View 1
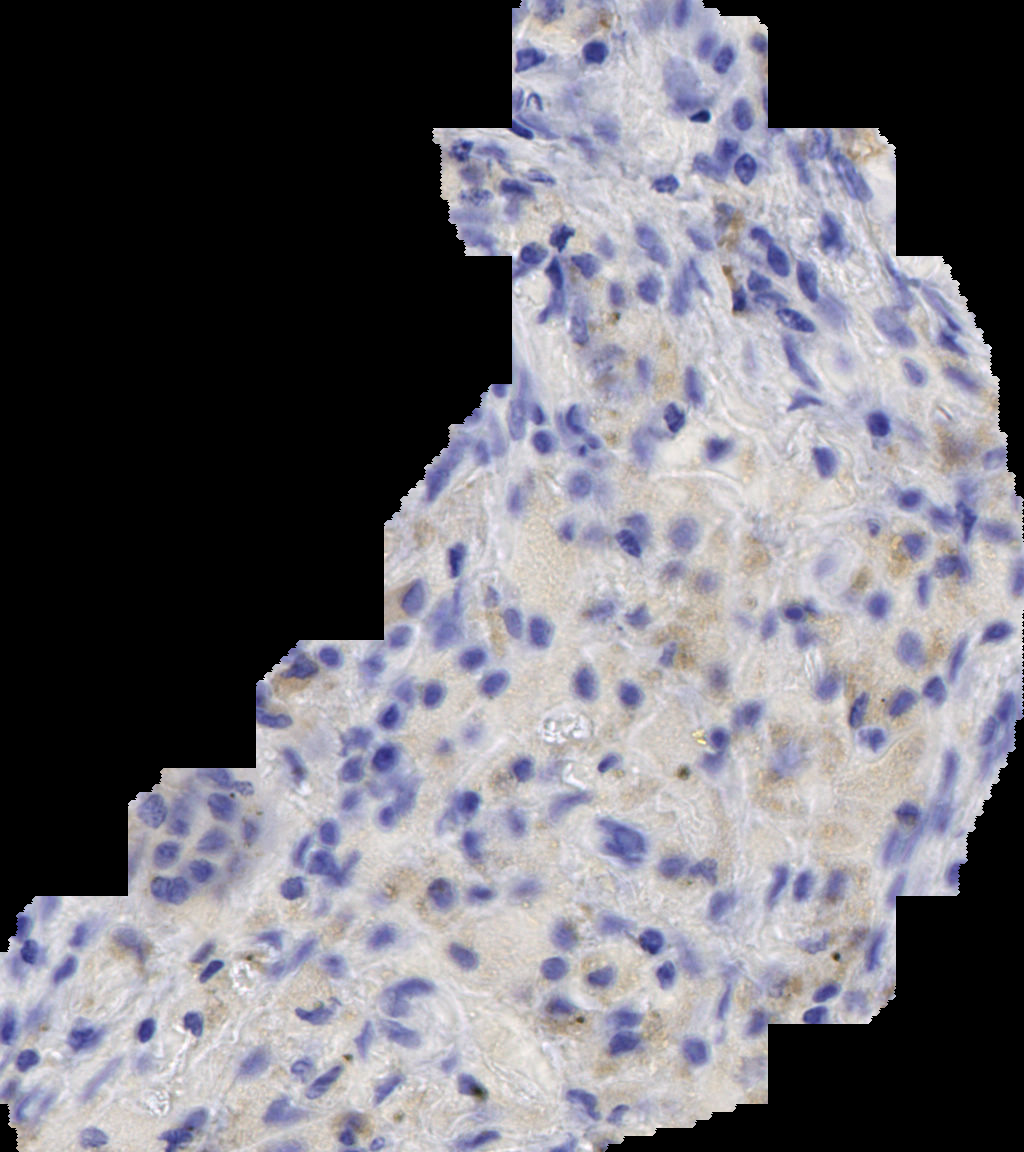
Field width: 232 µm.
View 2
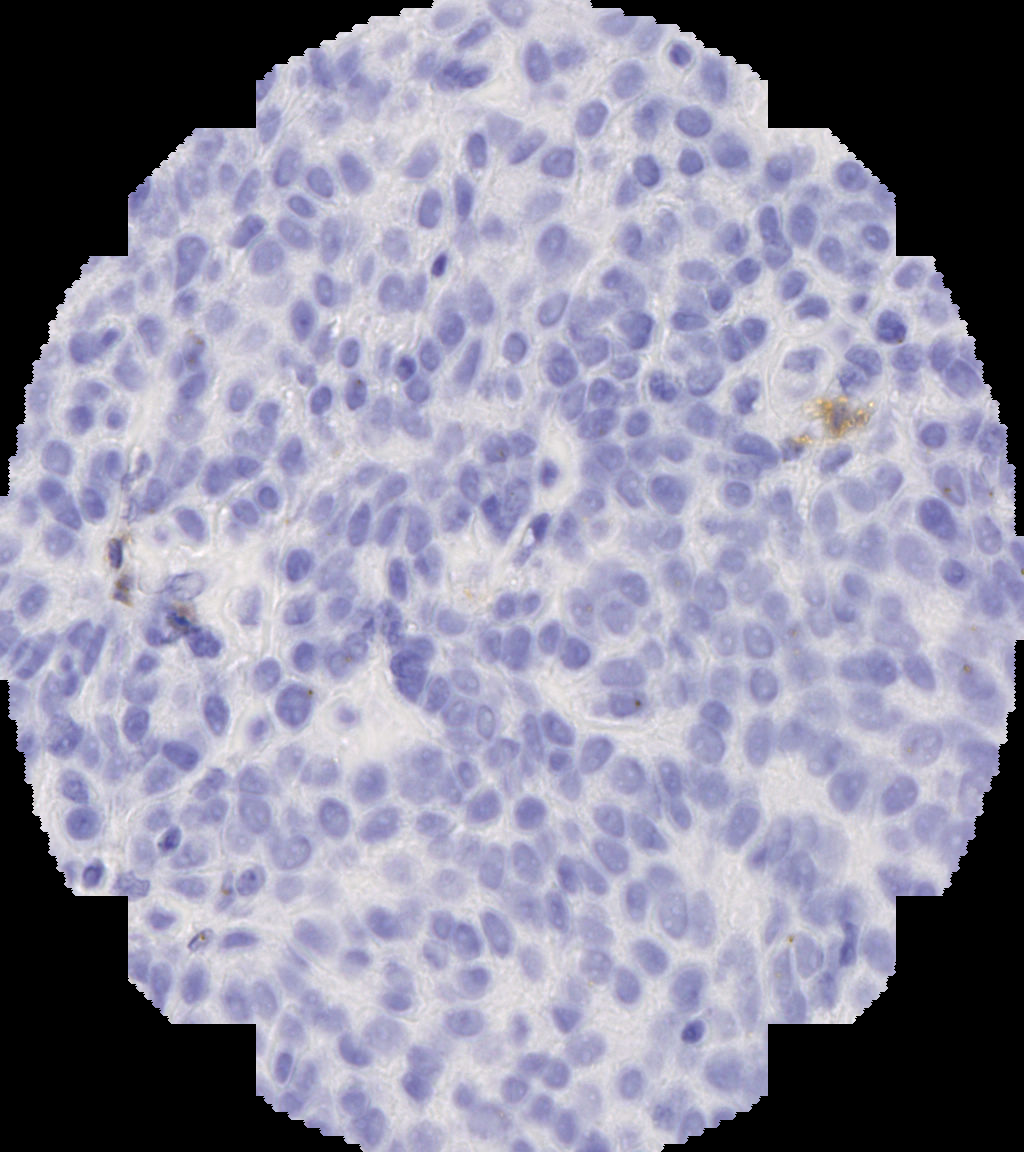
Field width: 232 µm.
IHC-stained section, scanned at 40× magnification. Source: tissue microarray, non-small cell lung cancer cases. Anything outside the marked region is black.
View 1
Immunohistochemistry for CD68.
Tissue type: stromal tissue.
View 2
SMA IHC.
This field shows tumor cells.